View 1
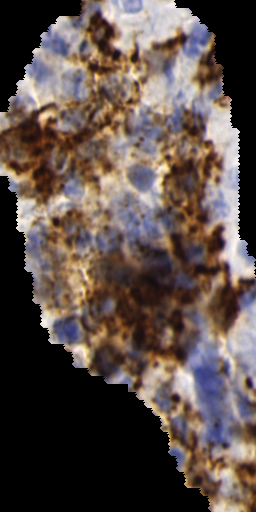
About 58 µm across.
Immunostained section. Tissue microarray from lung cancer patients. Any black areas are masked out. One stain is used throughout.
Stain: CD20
Tissue: immune cells
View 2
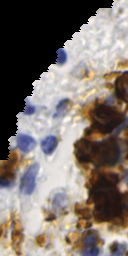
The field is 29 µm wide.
Tissue: immune cells
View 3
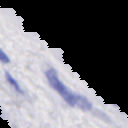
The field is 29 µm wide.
Tissue: stroma
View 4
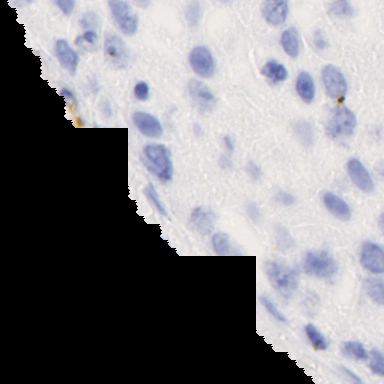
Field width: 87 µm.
Tissue: tumor
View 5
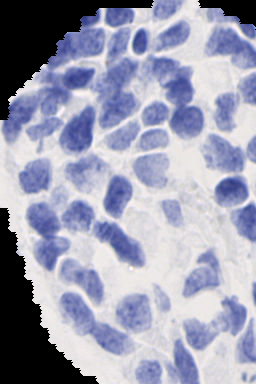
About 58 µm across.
Tissue: tumor
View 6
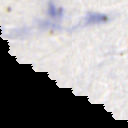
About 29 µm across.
Tissue: necrosis